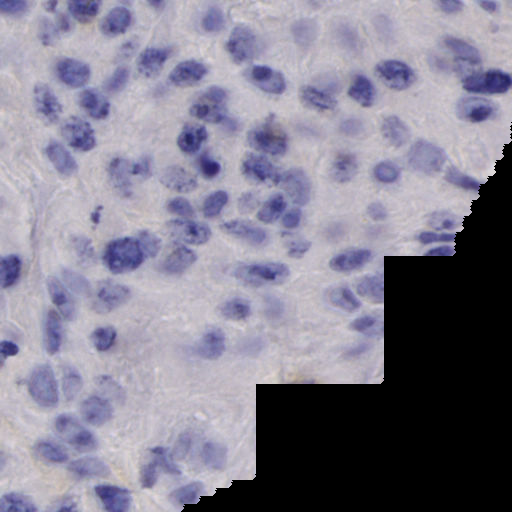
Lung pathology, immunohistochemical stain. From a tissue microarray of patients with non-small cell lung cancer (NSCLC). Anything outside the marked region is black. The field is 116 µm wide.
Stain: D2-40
Tissue: tumor